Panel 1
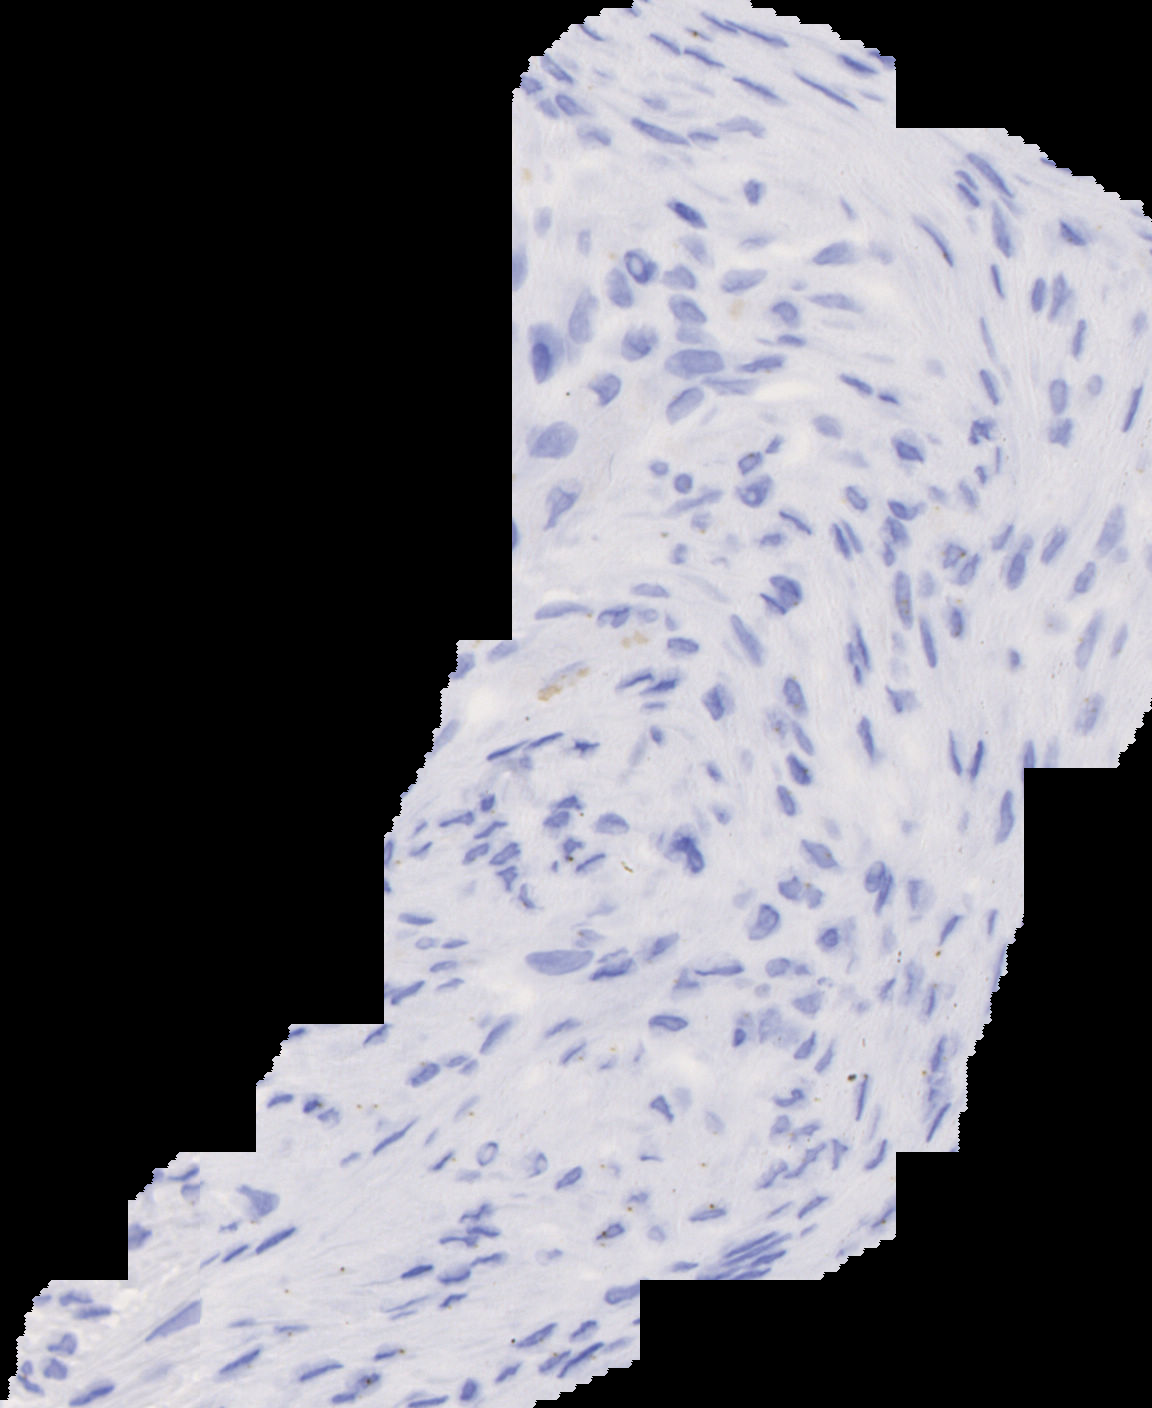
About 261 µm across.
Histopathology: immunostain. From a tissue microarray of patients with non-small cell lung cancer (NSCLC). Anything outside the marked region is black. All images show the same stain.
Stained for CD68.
Stroma.
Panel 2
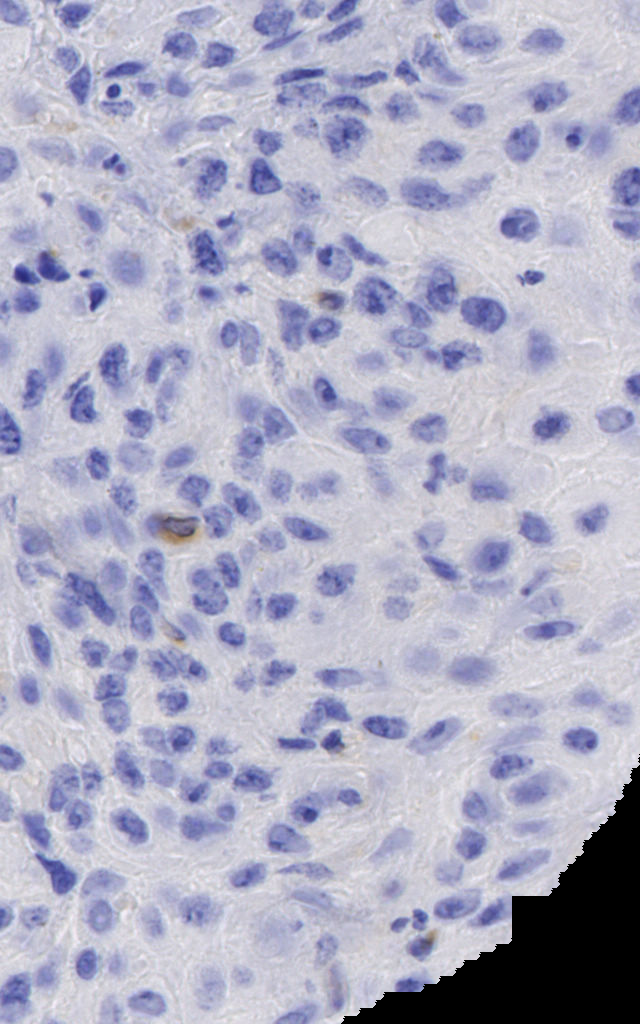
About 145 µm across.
Tumor tissue.
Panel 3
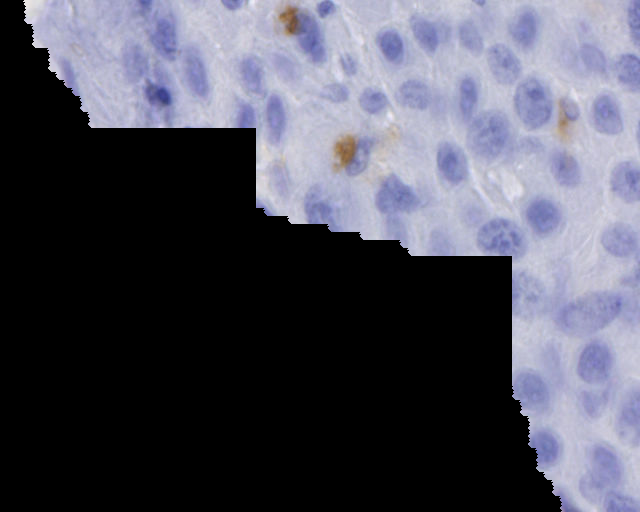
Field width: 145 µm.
The field consists mainly of tumor tissue.